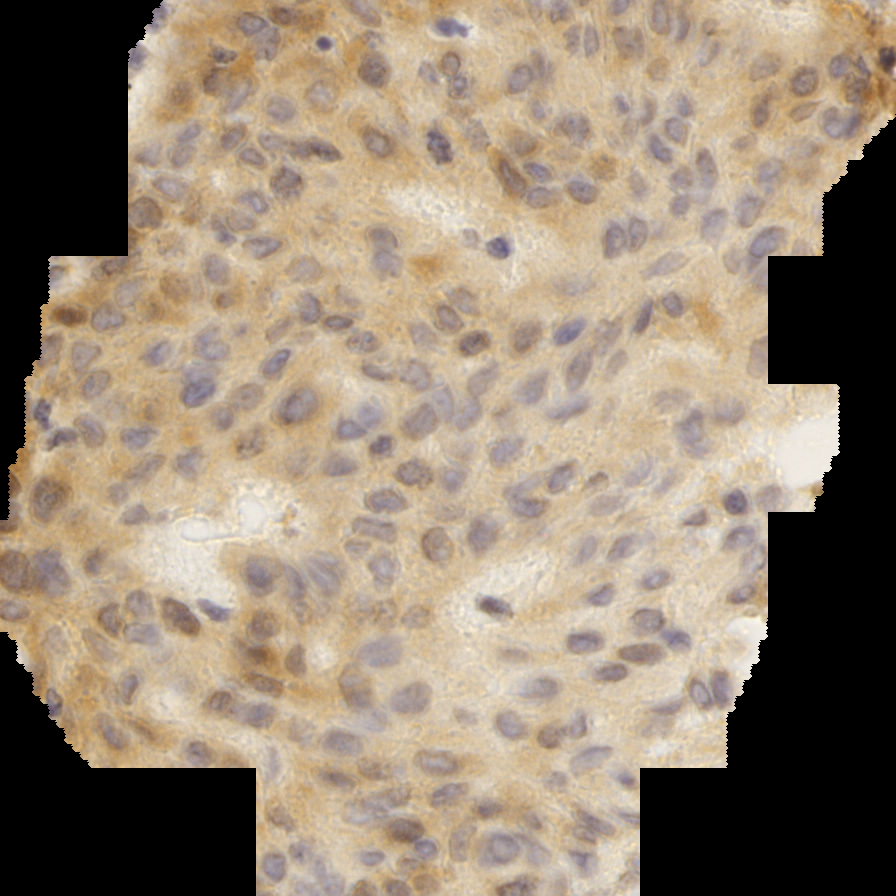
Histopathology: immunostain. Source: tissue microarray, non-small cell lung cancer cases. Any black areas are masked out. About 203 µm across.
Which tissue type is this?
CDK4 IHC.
Tumor tissue.